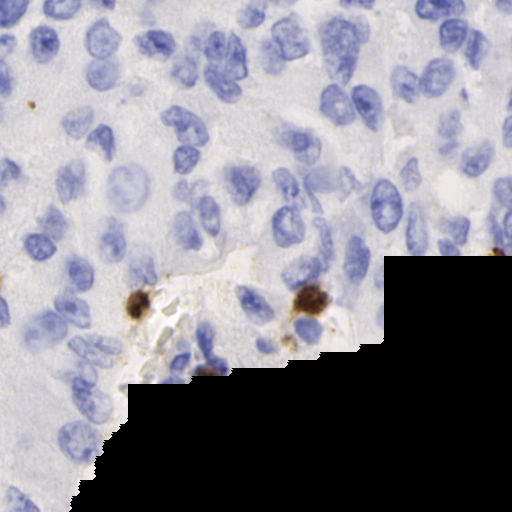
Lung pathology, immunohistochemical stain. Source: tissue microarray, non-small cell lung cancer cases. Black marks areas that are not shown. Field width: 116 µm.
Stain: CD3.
Predominantly tumor.